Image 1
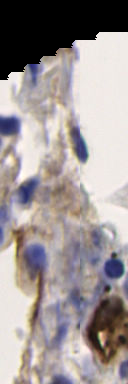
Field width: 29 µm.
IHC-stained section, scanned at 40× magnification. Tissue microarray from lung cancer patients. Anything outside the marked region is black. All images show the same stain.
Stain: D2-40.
The region was marked as alveoli.
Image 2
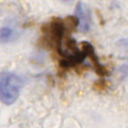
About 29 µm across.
Predominantly alveoli.